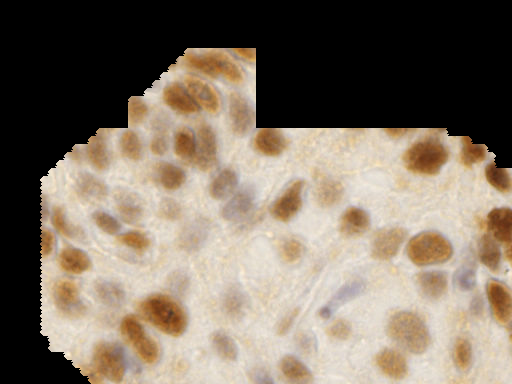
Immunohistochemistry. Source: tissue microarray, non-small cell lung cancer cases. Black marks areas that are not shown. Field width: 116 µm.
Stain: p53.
Tissue type: tumor cells.